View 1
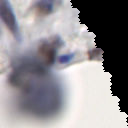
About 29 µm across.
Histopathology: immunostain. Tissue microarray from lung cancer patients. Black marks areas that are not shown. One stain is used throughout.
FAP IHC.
This field shows alveoli.
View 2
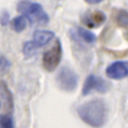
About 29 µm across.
Alveoli.
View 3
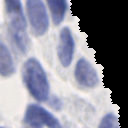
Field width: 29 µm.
Tumor cells.